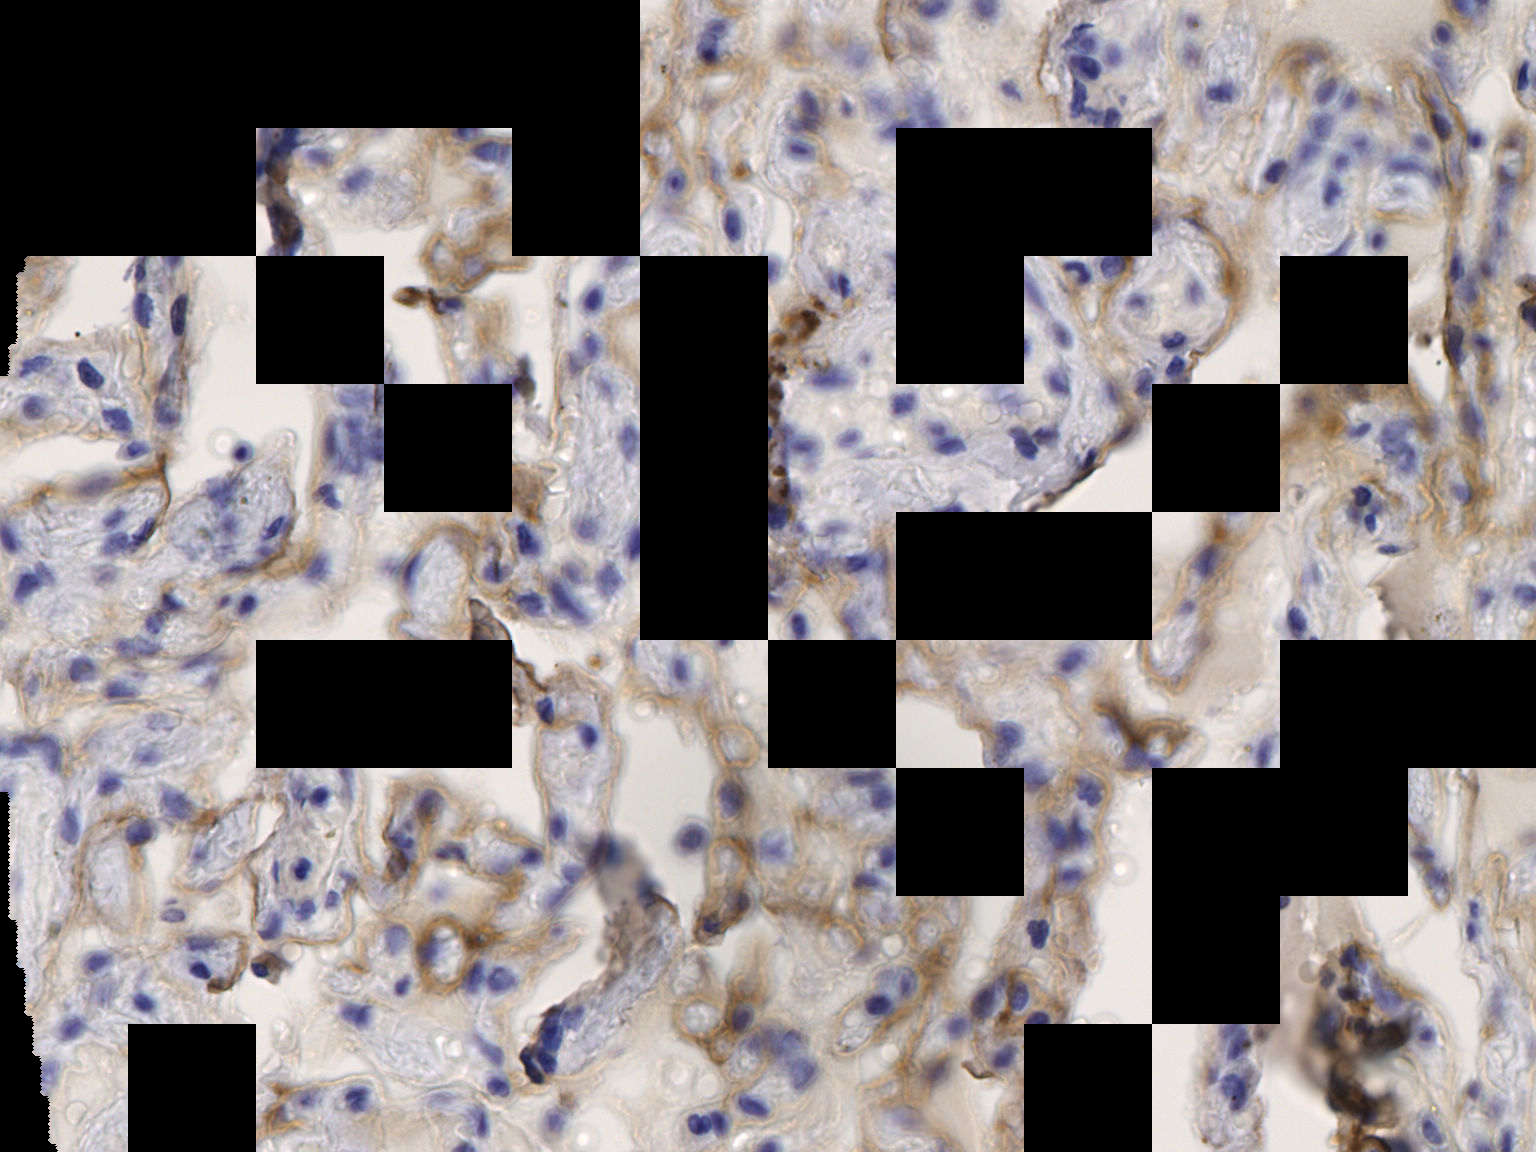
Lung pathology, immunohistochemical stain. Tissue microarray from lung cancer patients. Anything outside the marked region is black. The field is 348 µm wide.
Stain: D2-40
Tissue: alveoli